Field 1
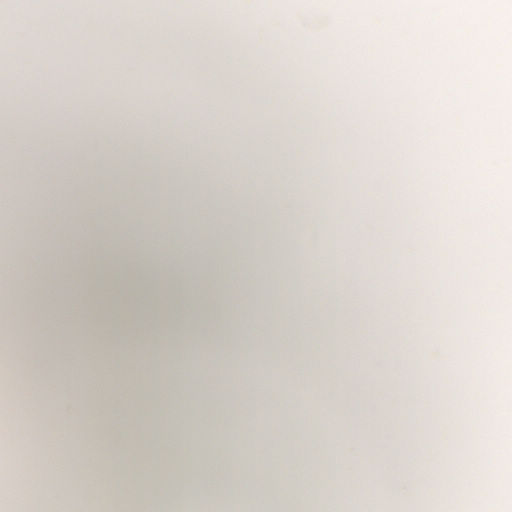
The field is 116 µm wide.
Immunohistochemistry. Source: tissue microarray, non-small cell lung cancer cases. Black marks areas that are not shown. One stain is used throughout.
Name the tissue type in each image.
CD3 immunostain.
Background.
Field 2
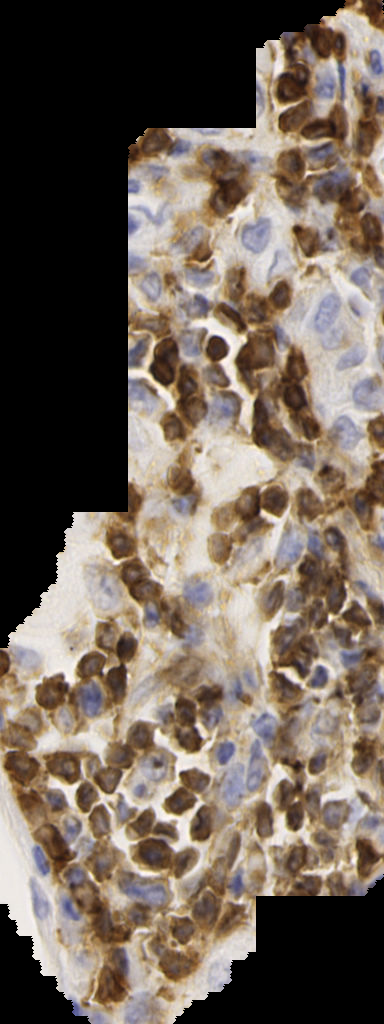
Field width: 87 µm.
Immune cells.